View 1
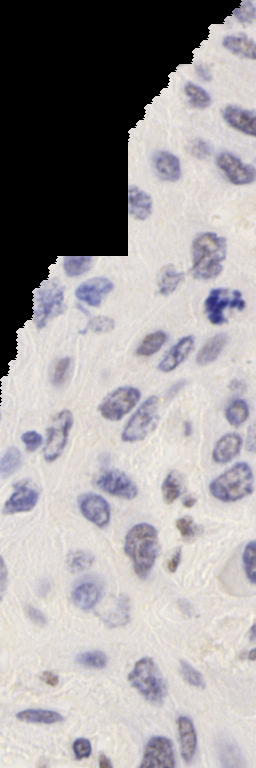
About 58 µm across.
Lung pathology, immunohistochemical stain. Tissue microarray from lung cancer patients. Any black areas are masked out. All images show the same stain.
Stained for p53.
Tumor cells.
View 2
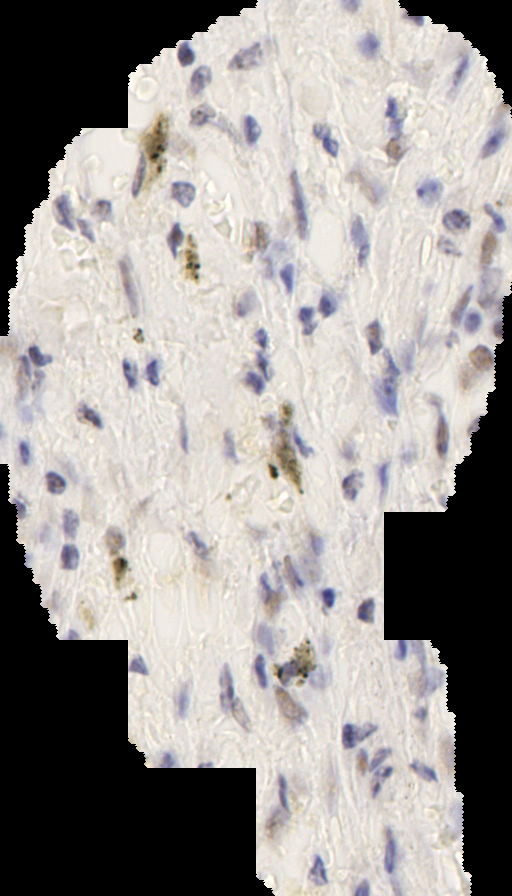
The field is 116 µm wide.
Stromal tissue.